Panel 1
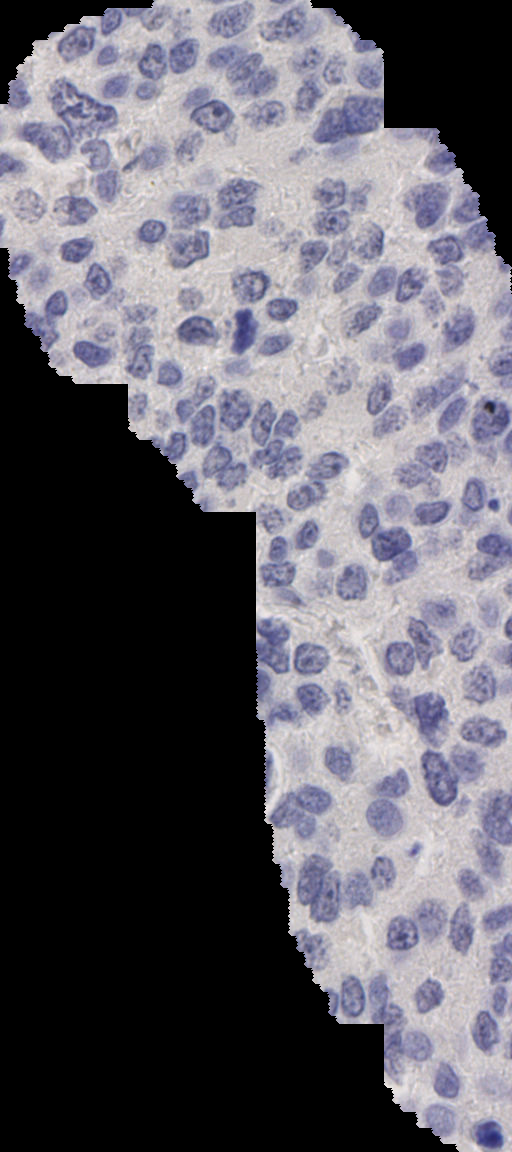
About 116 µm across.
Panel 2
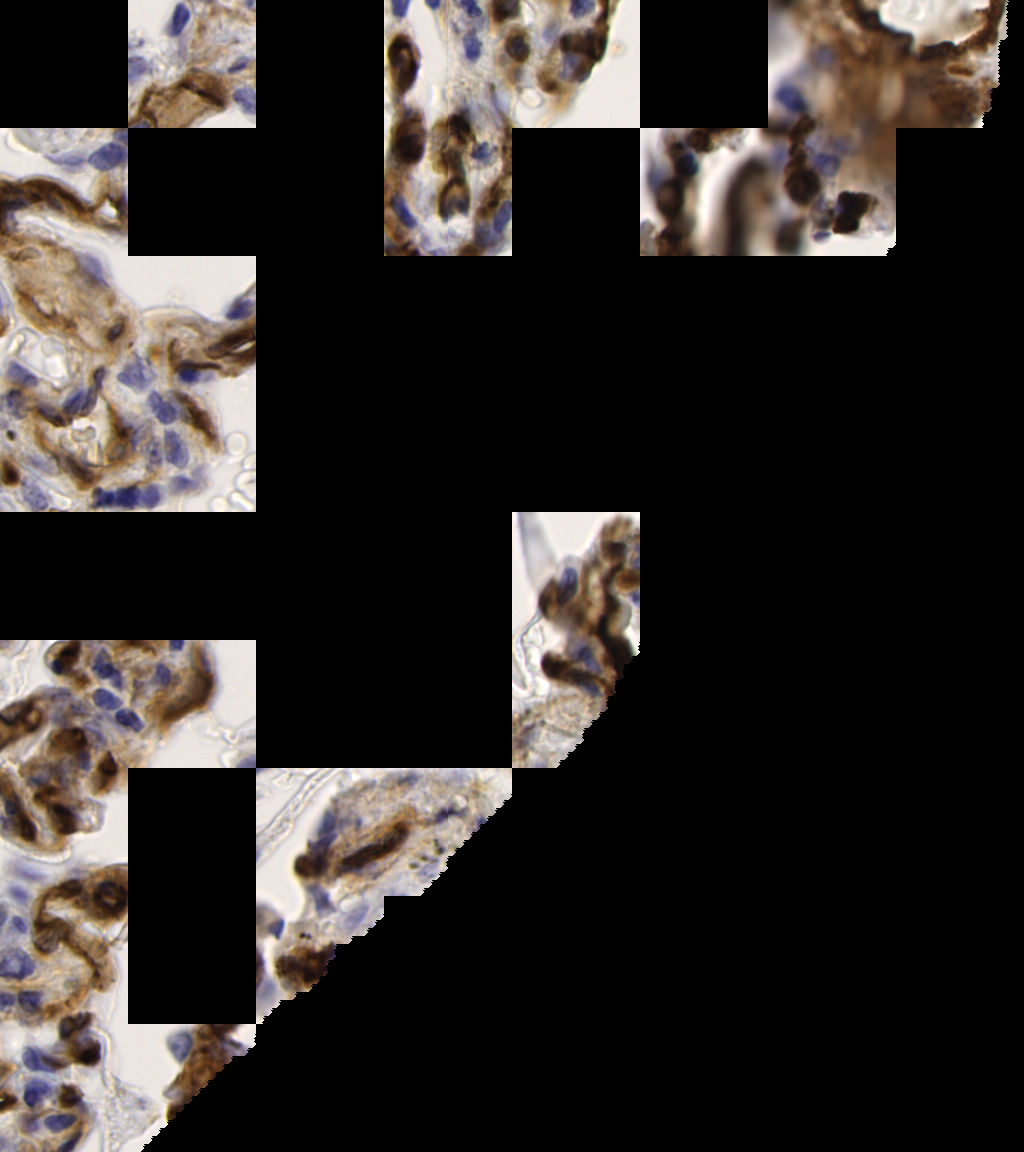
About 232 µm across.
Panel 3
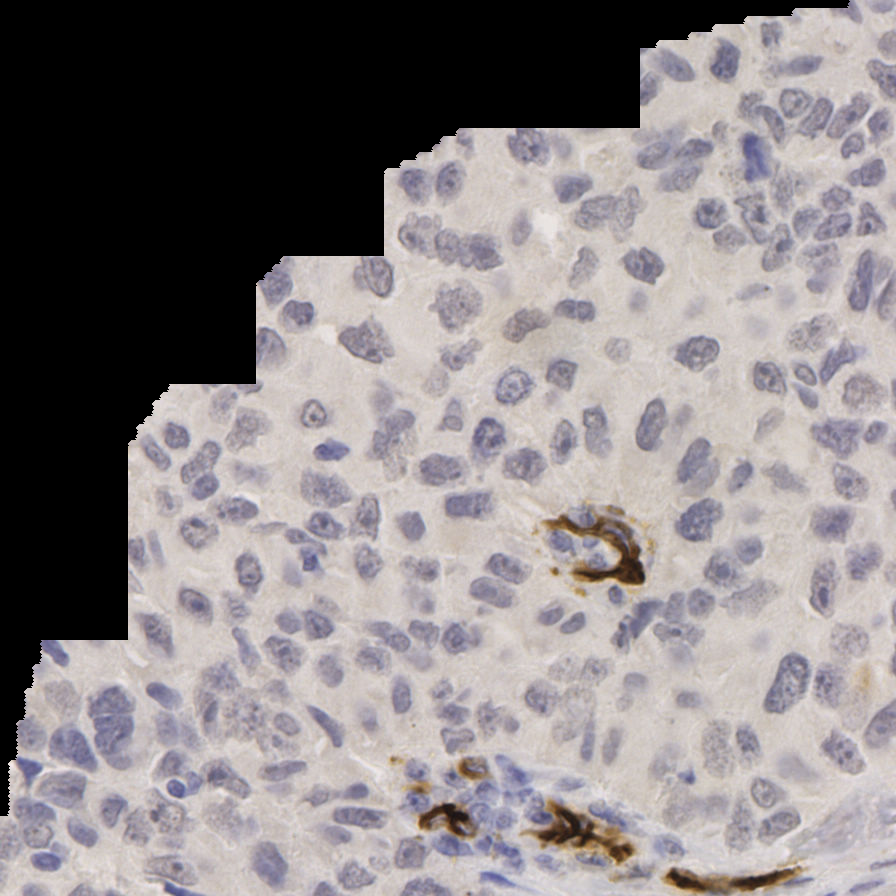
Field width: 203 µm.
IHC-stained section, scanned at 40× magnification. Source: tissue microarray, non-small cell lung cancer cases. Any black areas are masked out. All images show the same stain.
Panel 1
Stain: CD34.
The region was marked as tumor tissue.
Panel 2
The region was marked as alveolar tissue.
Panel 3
Tissue type: tumor tissue.